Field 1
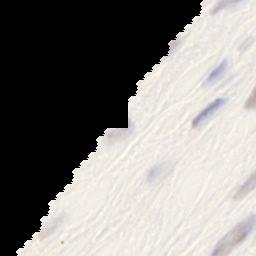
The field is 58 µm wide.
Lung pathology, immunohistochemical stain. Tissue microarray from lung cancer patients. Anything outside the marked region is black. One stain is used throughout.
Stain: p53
Tissue: stroma
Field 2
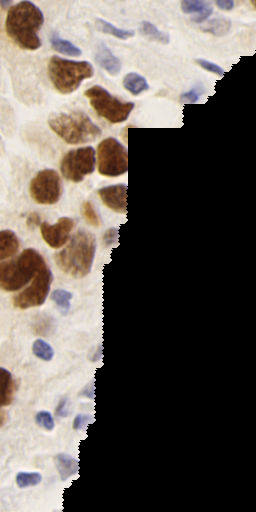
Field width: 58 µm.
Tissue: tumor
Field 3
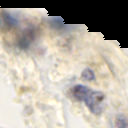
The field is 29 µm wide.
Tissue: alveoli
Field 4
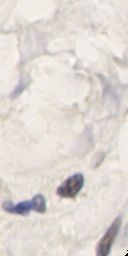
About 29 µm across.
Tissue: stroma
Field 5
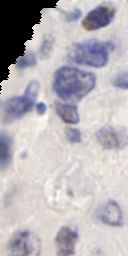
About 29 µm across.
Tissue: tumor
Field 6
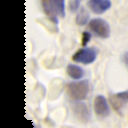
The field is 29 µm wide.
Tissue: alveoli